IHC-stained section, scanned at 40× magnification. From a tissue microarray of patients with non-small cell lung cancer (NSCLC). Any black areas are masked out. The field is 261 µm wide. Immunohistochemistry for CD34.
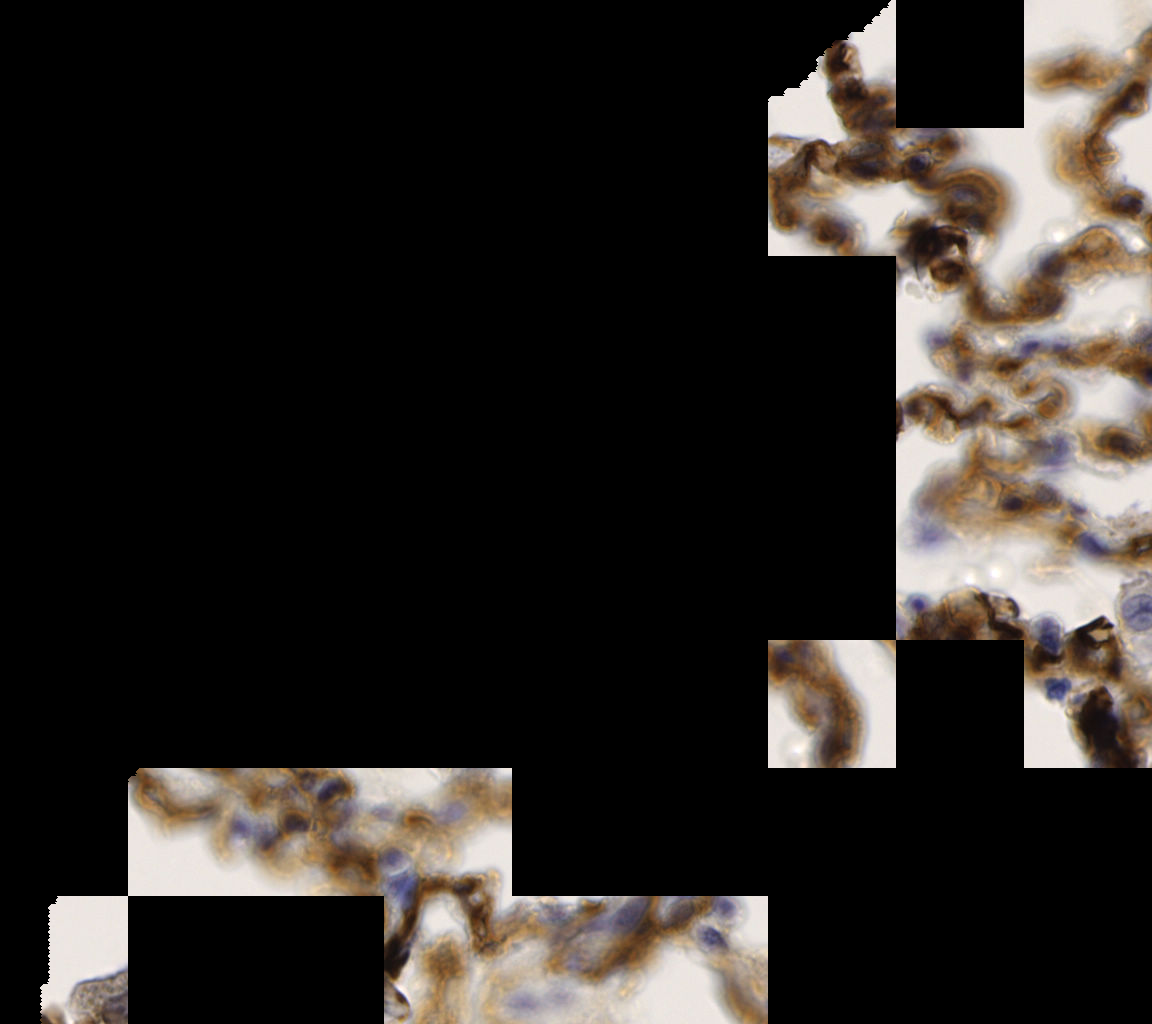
{"tissue": "alveoli"}